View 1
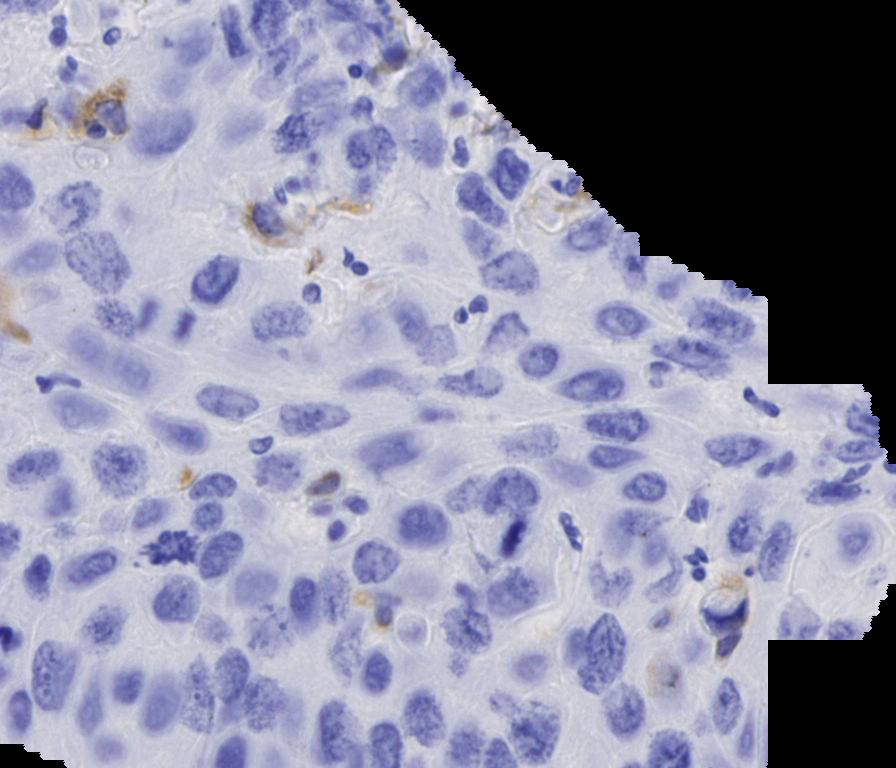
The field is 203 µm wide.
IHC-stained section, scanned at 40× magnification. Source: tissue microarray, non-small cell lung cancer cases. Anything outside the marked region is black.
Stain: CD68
Tissue: tumor
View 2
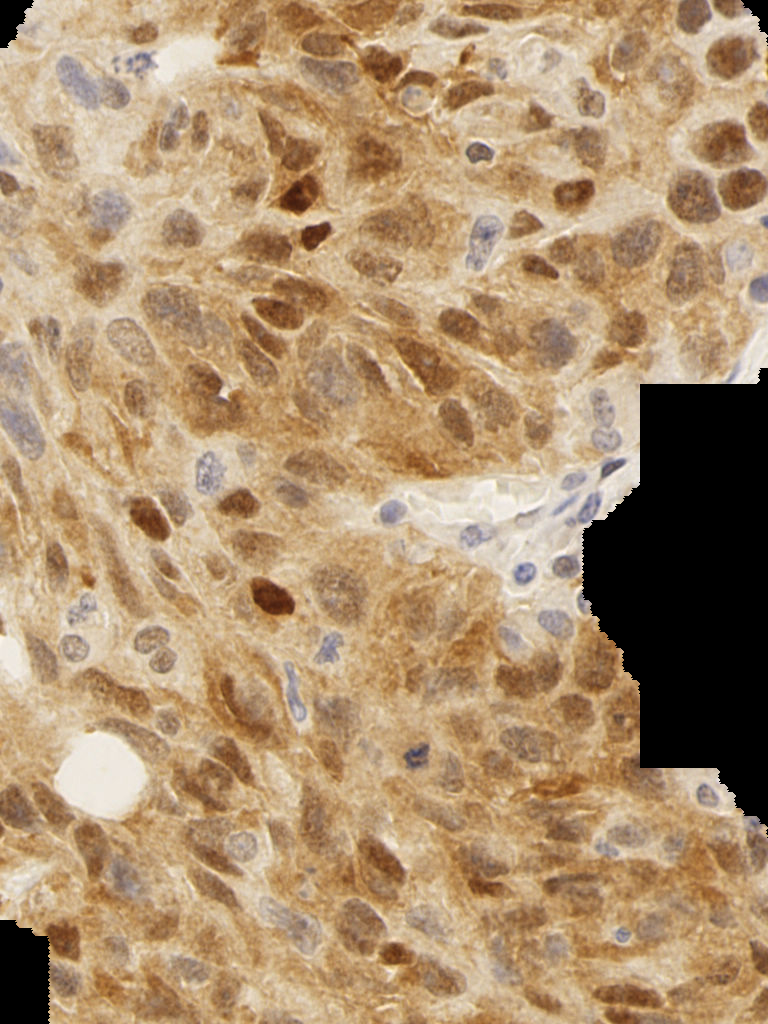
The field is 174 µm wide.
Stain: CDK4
Tissue: tumor
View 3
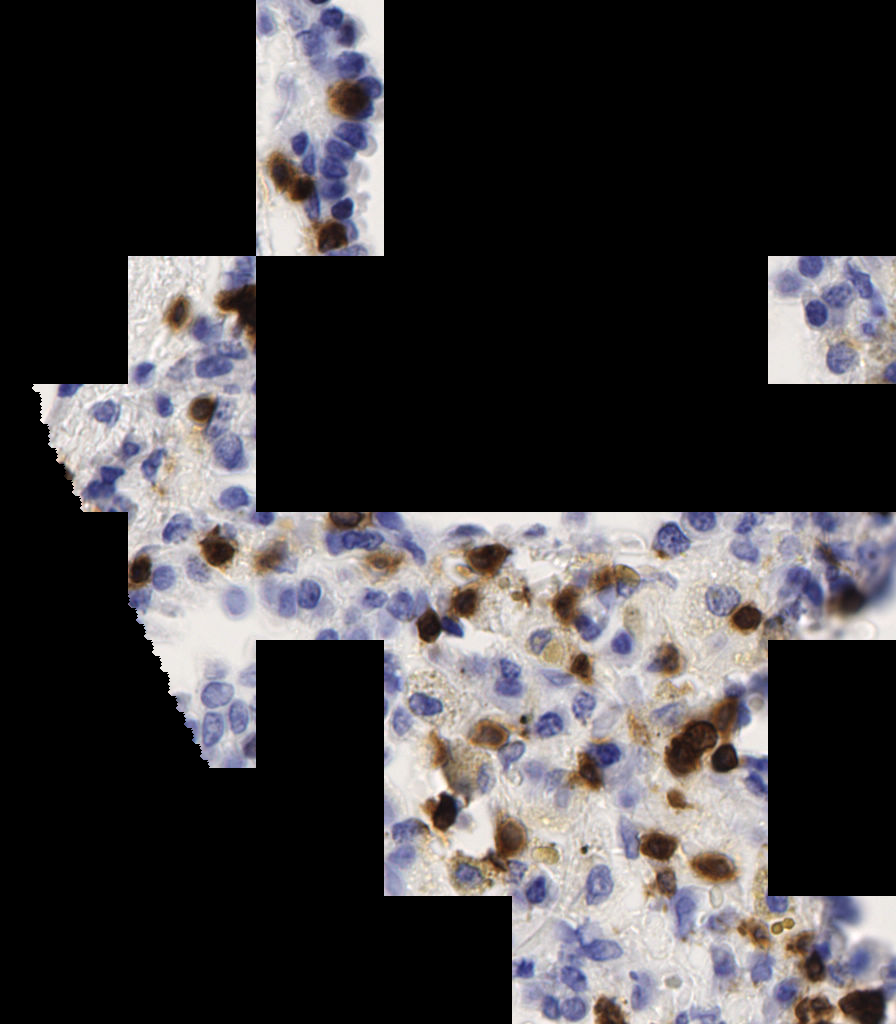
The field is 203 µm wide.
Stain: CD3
Tissue: alveoli
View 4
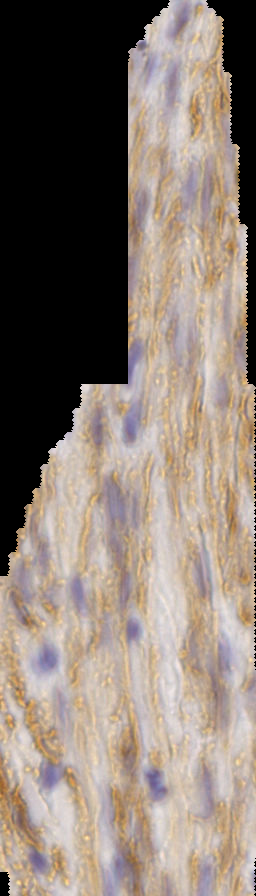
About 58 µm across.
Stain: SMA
Tissue: stroma